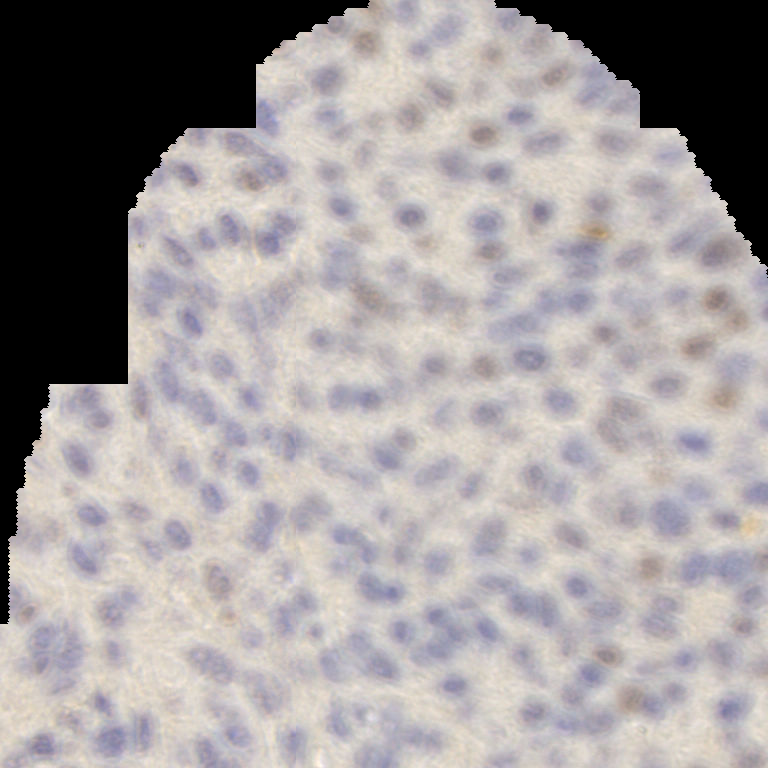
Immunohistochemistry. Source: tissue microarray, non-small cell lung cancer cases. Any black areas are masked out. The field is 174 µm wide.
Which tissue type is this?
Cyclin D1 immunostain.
Tumor cells.